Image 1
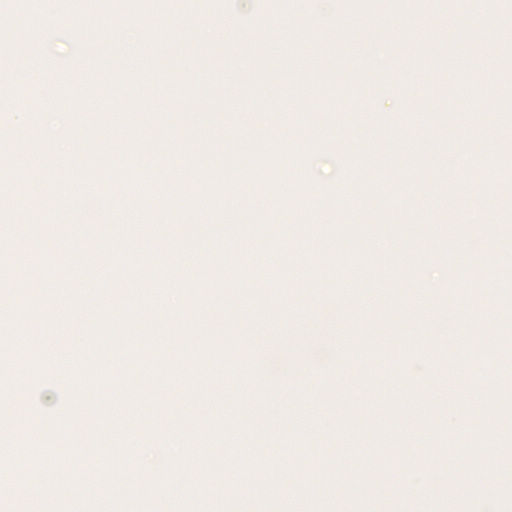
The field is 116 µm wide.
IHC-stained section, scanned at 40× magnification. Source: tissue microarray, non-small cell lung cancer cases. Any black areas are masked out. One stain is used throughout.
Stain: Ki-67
Tissue: background
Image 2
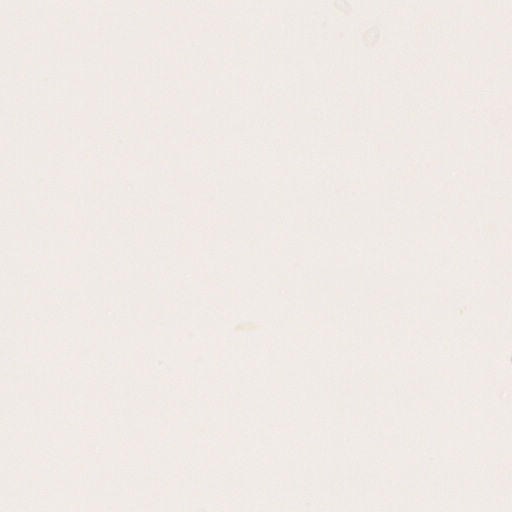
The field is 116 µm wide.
Tissue: background
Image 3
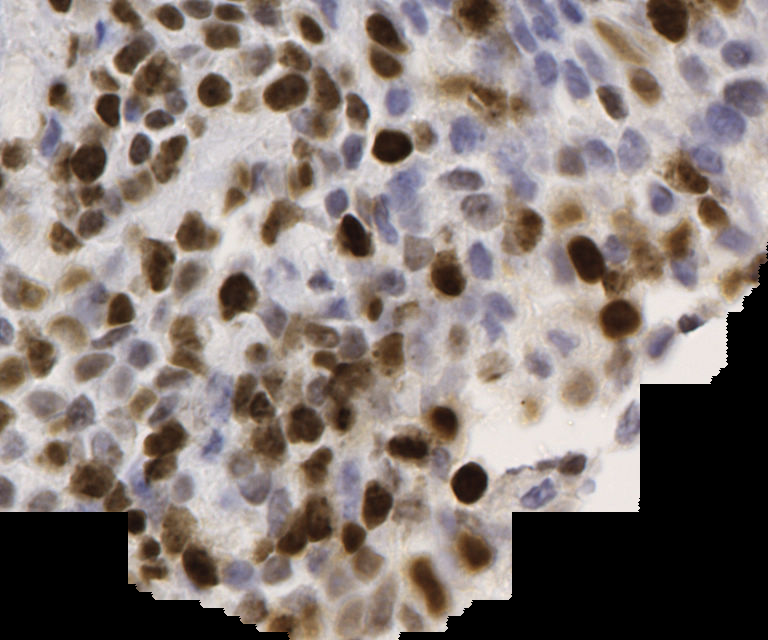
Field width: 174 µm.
Tissue: tumor